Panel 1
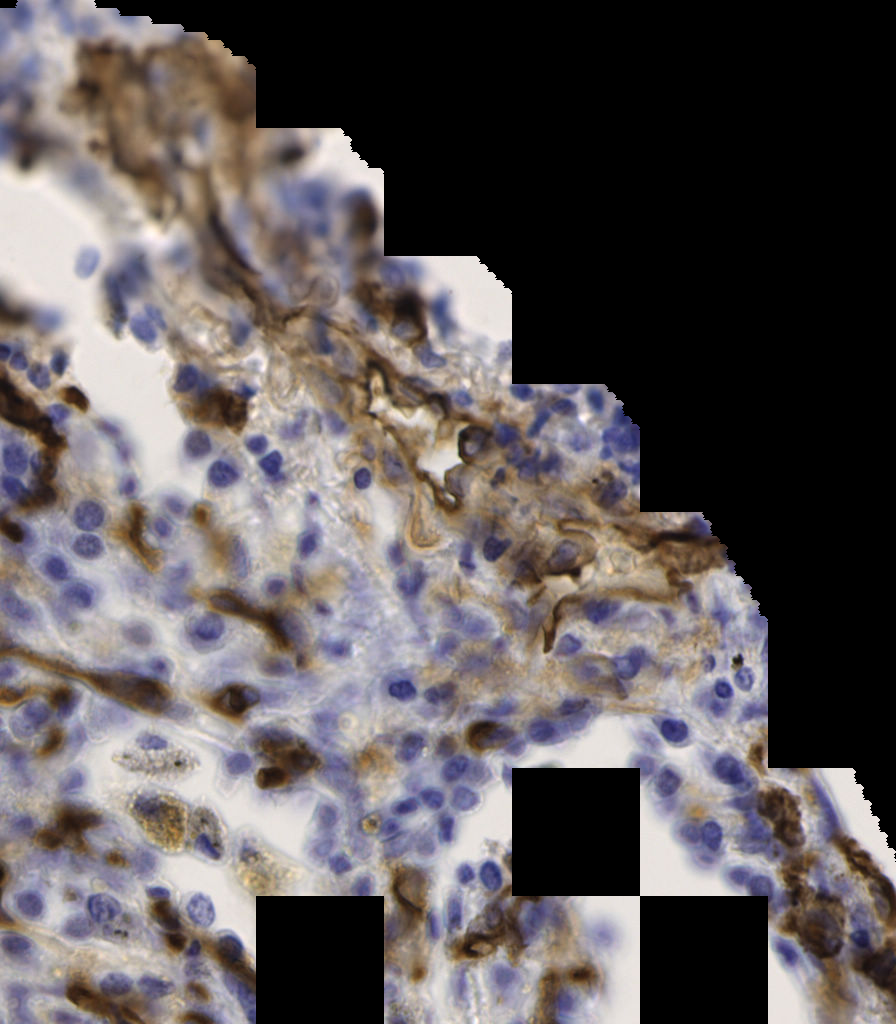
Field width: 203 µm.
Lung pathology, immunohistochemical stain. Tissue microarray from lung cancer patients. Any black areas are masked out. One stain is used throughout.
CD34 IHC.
{"tissue": "alveoli"}
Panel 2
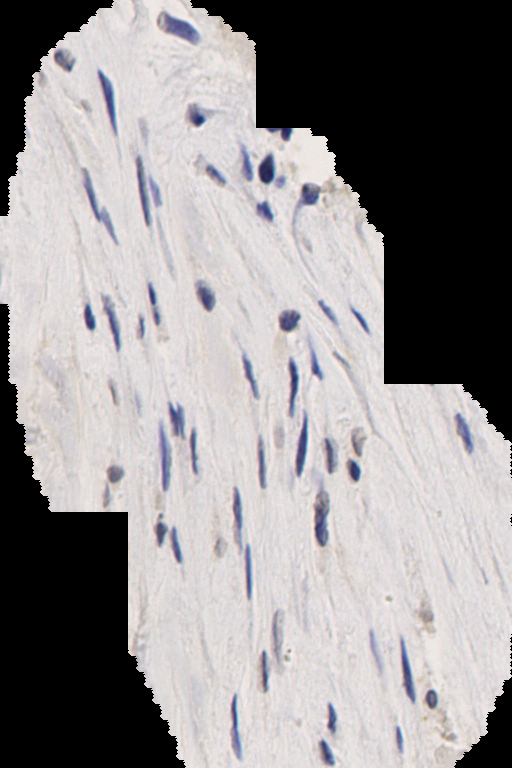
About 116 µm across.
{"tissue": "stroma"}